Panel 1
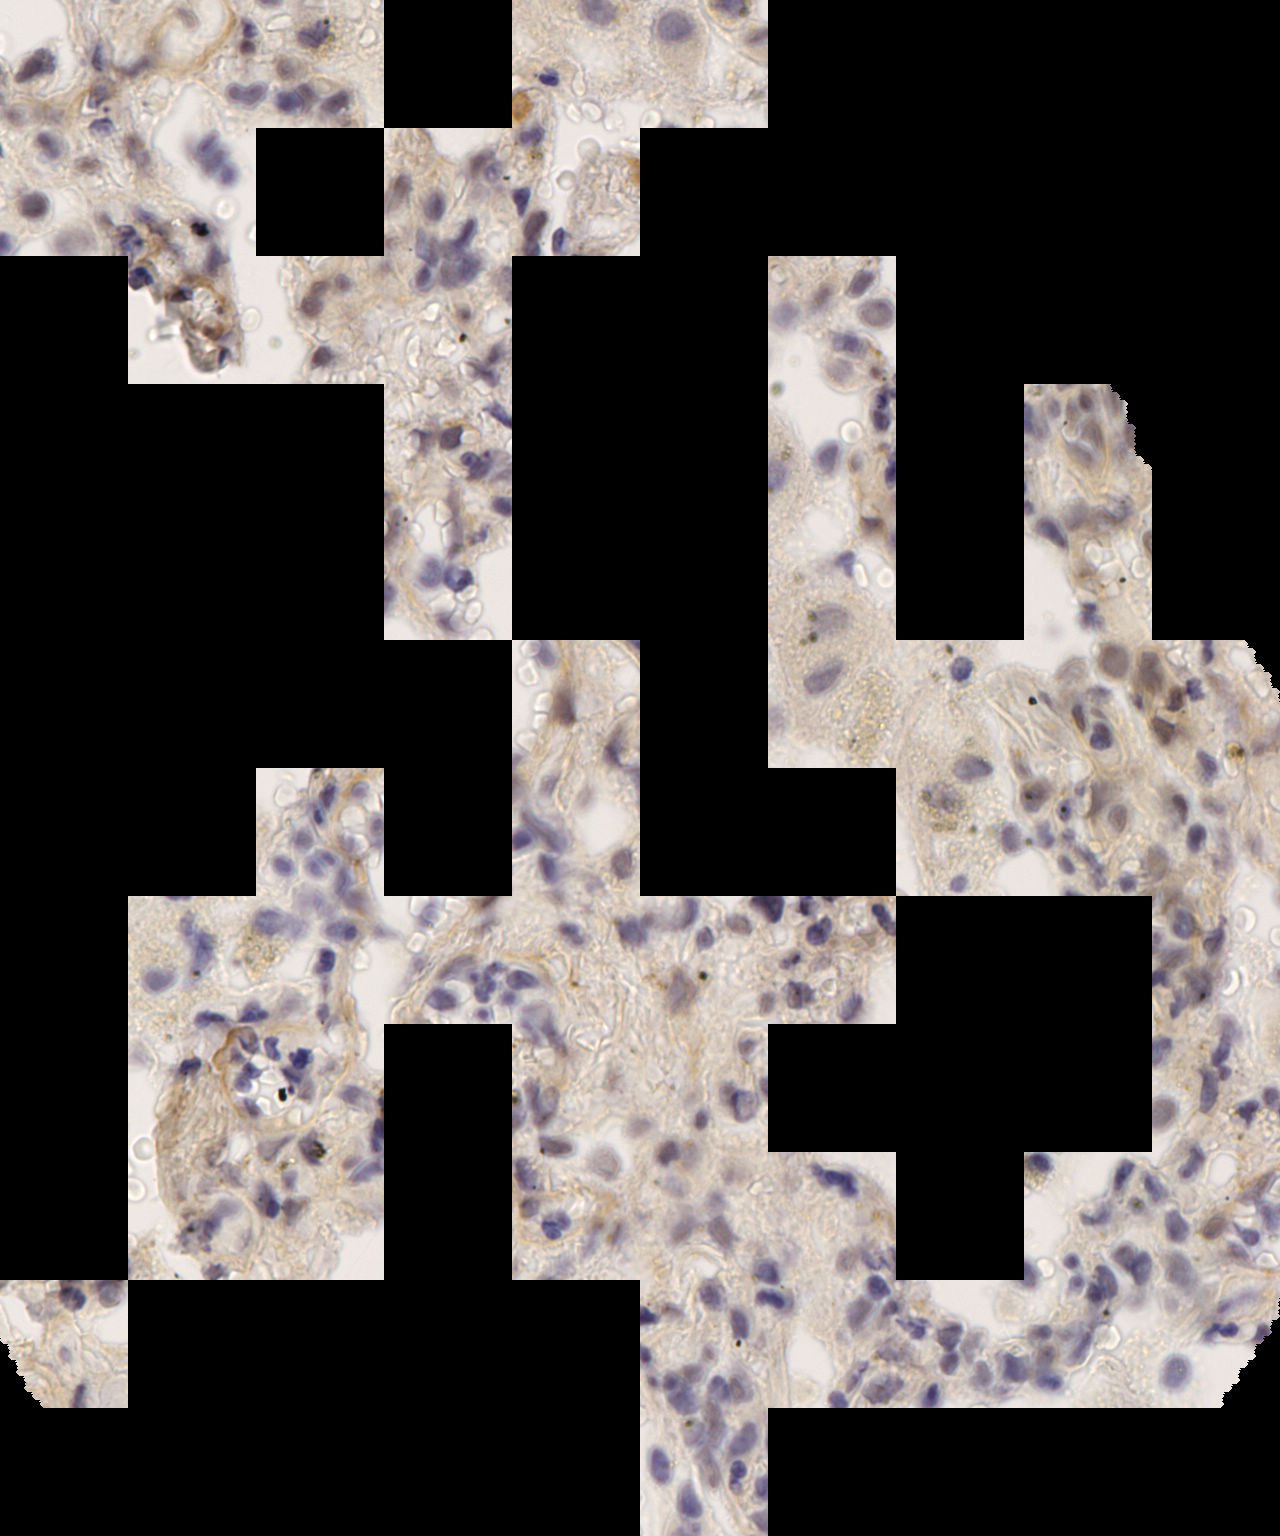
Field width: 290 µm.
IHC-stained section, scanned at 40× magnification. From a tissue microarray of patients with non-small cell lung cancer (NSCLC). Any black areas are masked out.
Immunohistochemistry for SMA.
The field consists mainly of alveoli.
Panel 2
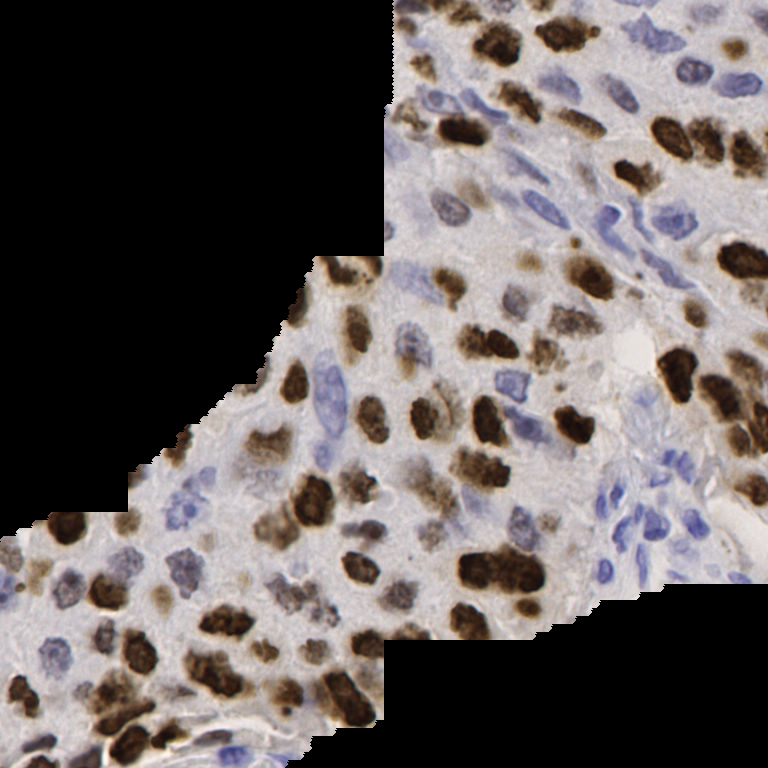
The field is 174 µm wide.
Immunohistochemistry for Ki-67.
This field shows tumor cells.